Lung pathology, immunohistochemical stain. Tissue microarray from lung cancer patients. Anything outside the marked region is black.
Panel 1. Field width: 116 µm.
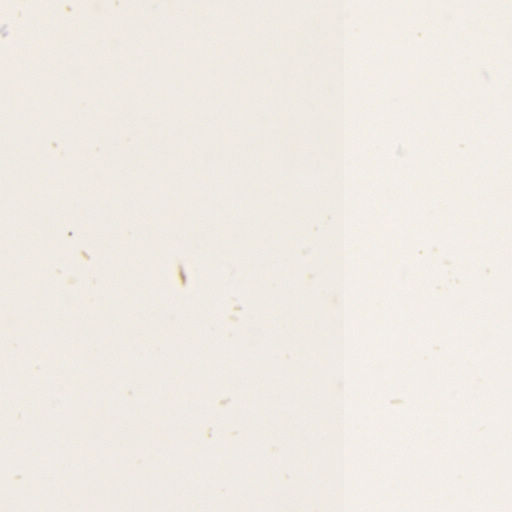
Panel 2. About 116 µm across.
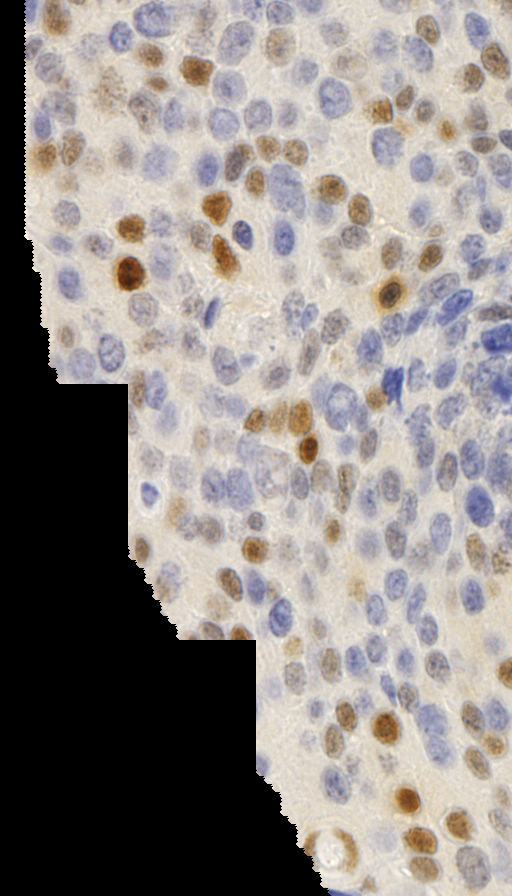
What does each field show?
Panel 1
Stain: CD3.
Background.
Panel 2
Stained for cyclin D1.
Tumor.